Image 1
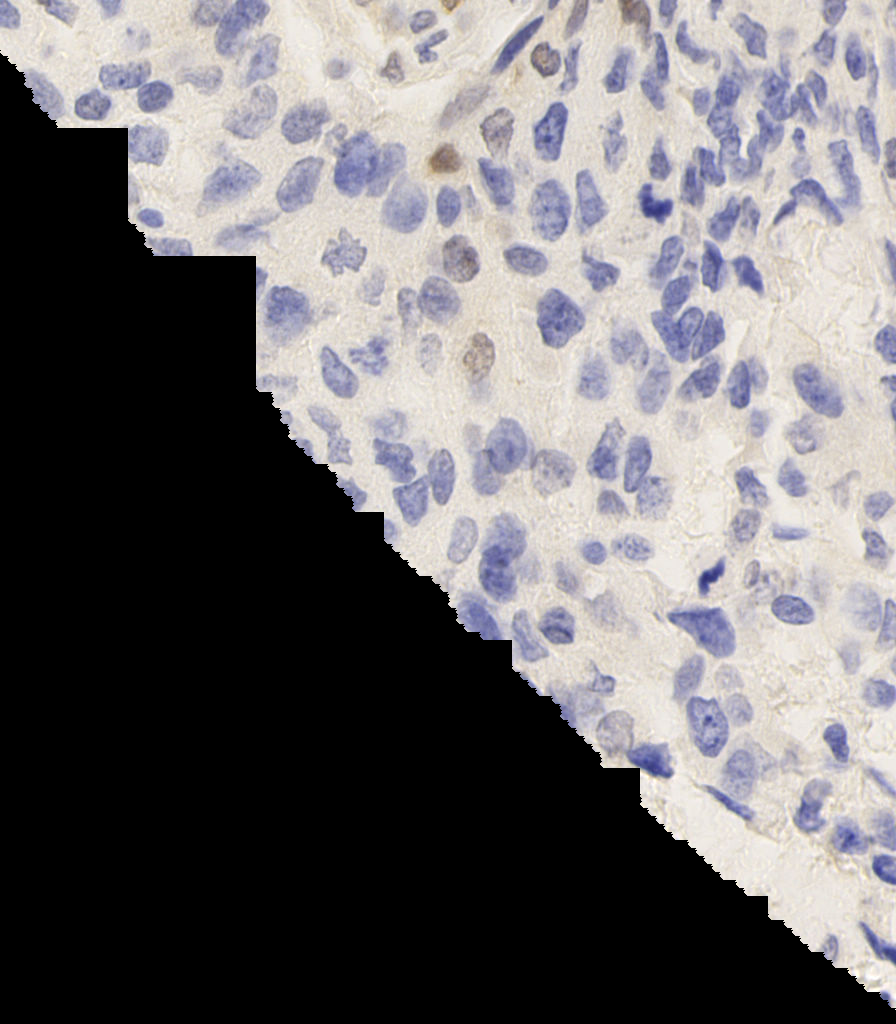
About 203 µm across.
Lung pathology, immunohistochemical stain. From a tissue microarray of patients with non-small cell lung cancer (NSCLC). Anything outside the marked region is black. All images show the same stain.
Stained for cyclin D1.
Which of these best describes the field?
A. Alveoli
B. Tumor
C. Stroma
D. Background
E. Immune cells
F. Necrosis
B. Tumor
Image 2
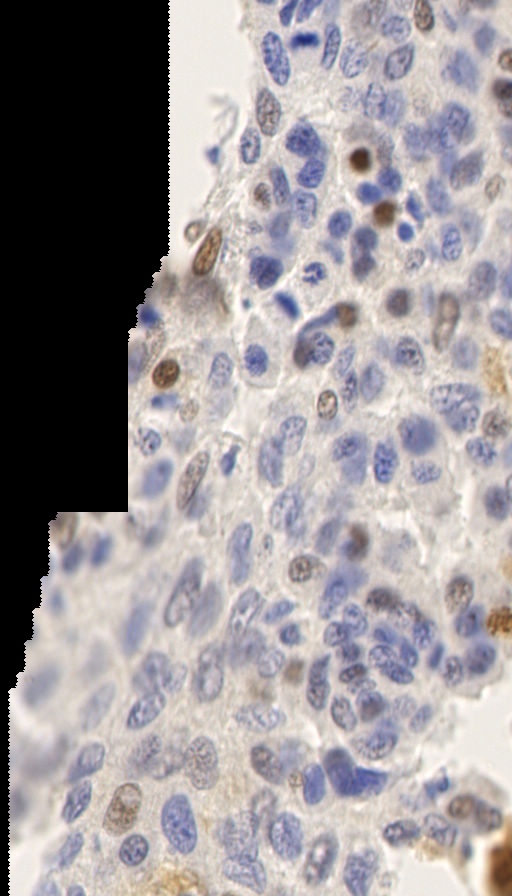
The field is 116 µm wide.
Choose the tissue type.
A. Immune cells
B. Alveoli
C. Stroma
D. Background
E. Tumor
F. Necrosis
E. Tumor